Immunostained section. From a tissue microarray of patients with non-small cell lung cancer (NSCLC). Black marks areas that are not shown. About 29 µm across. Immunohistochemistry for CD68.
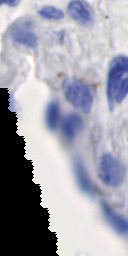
The region was marked as alveoli.